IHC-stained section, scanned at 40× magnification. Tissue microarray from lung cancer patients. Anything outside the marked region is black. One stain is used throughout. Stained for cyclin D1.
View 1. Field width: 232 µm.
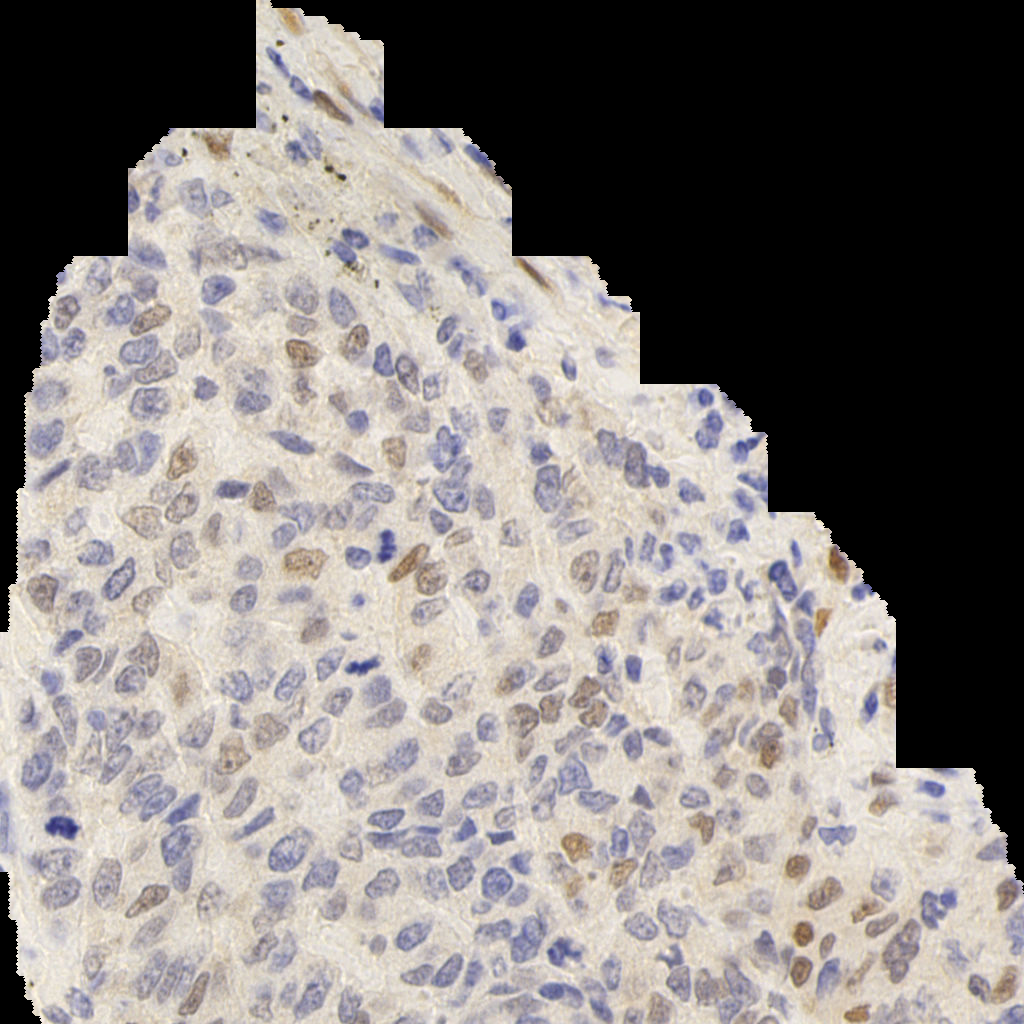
Tissue type: tumor cells.
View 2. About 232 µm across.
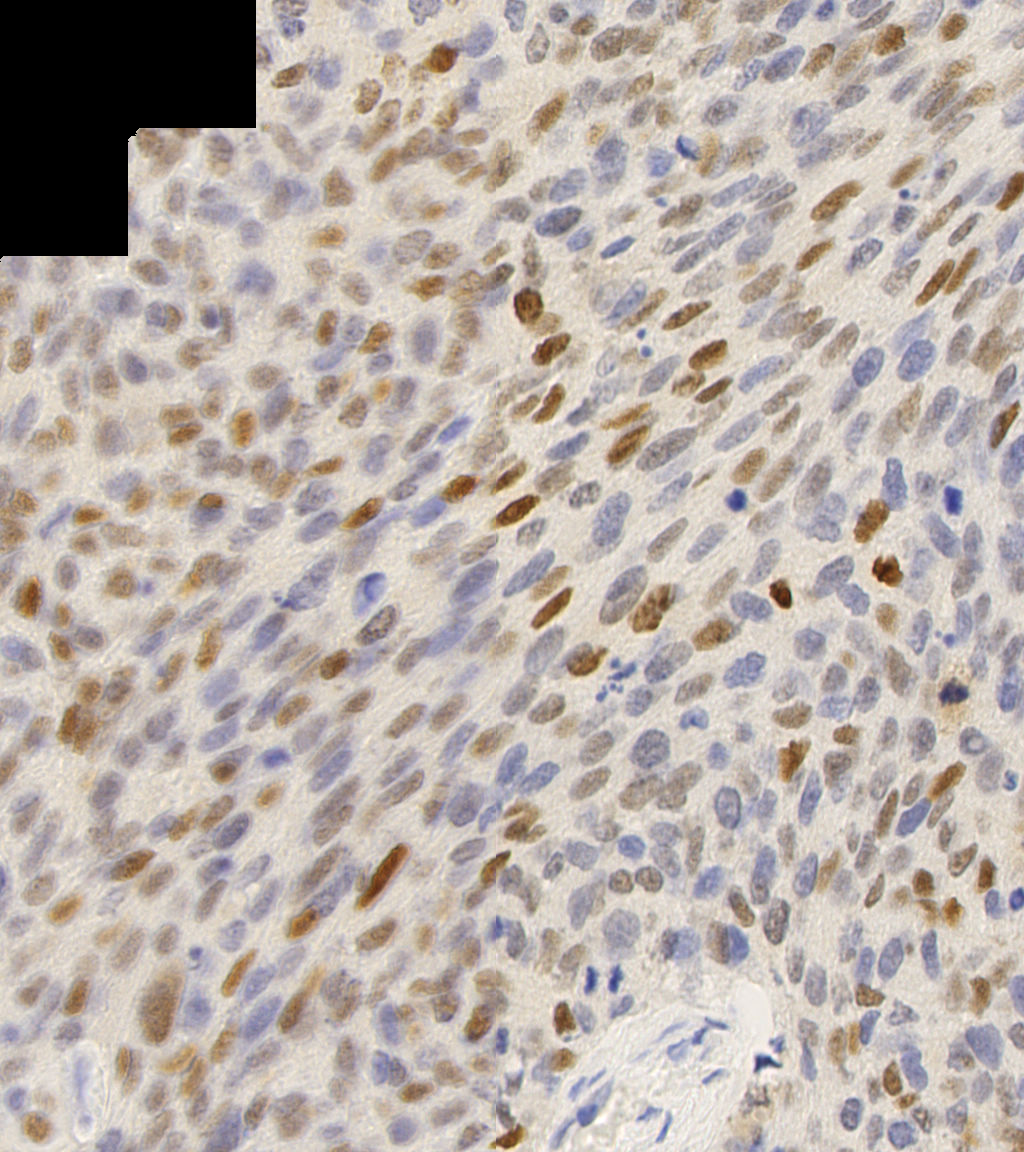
This field shows tumor cells.
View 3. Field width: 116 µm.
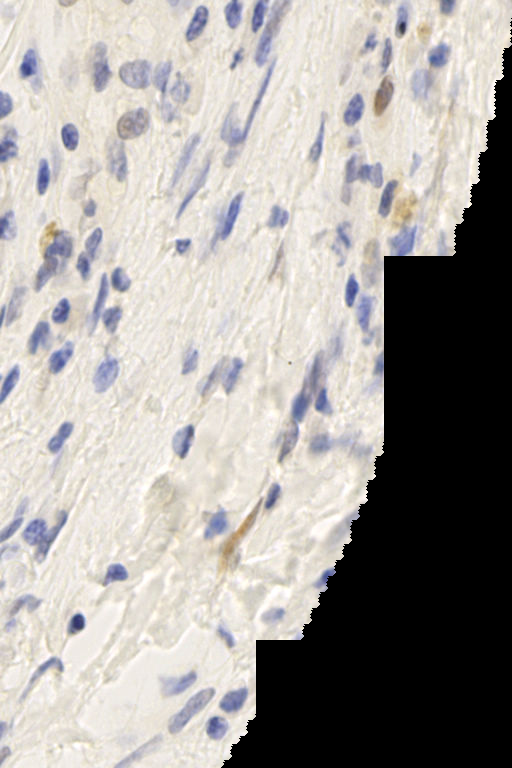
The region was marked as stroma.